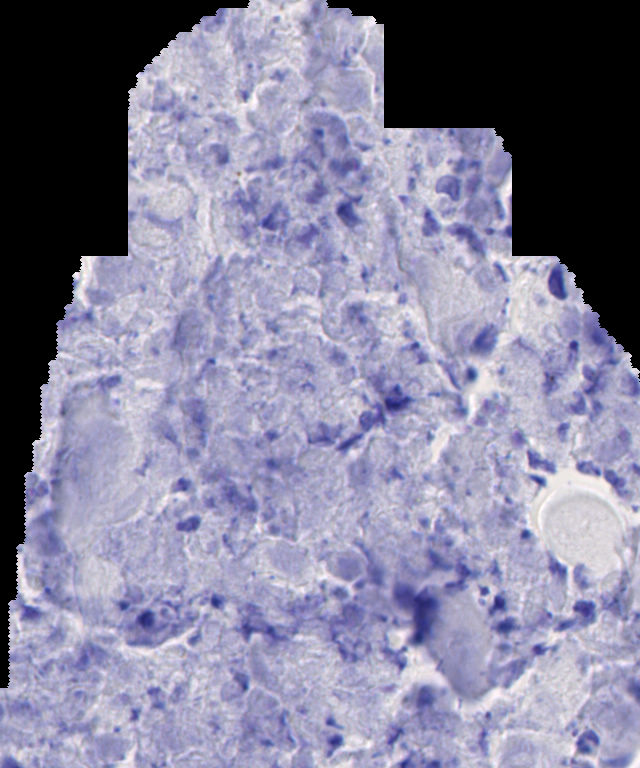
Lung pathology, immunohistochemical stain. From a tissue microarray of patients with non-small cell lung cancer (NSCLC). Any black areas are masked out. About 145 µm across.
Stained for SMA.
{"tissue": "necrosis"}